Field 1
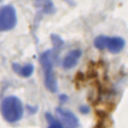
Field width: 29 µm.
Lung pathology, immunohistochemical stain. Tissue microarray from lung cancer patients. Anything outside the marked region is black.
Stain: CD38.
Alveolar tissue.
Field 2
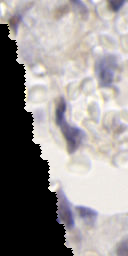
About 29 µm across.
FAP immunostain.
This field shows alveolar tissue.